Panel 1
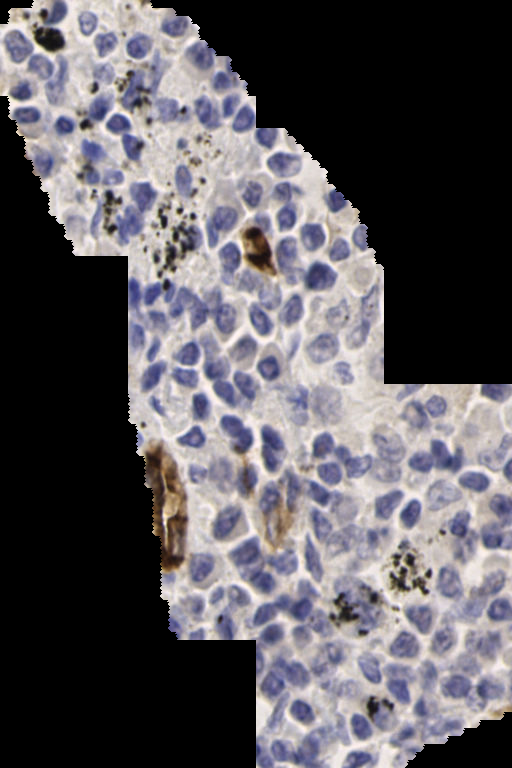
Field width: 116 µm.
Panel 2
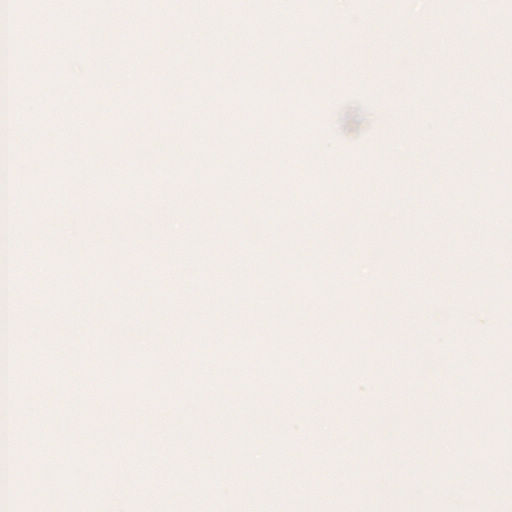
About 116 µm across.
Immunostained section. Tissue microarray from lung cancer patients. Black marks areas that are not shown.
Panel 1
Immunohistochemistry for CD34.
{"tissue": "immune cells"}
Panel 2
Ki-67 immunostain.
{"tissue": "background"}